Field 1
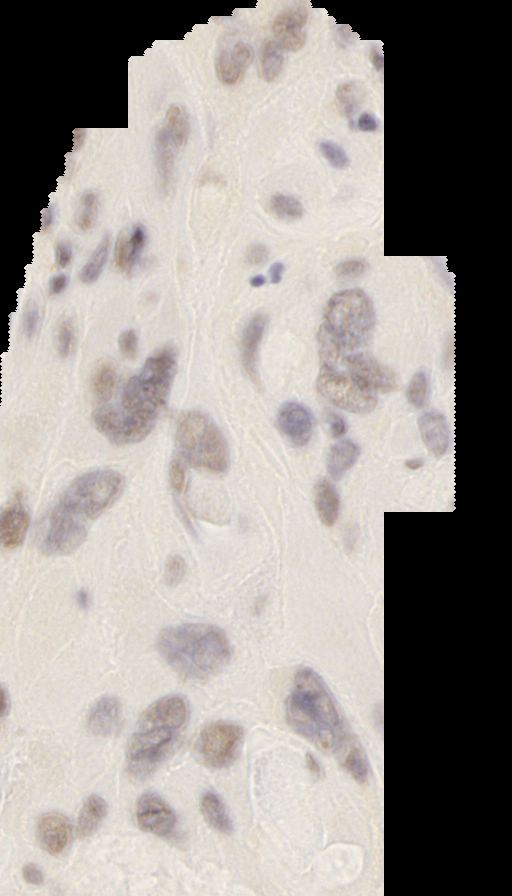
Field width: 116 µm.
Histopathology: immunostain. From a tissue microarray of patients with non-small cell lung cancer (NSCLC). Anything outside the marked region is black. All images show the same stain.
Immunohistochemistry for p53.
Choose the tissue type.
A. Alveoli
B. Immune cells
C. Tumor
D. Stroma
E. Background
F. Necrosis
C. Tumor
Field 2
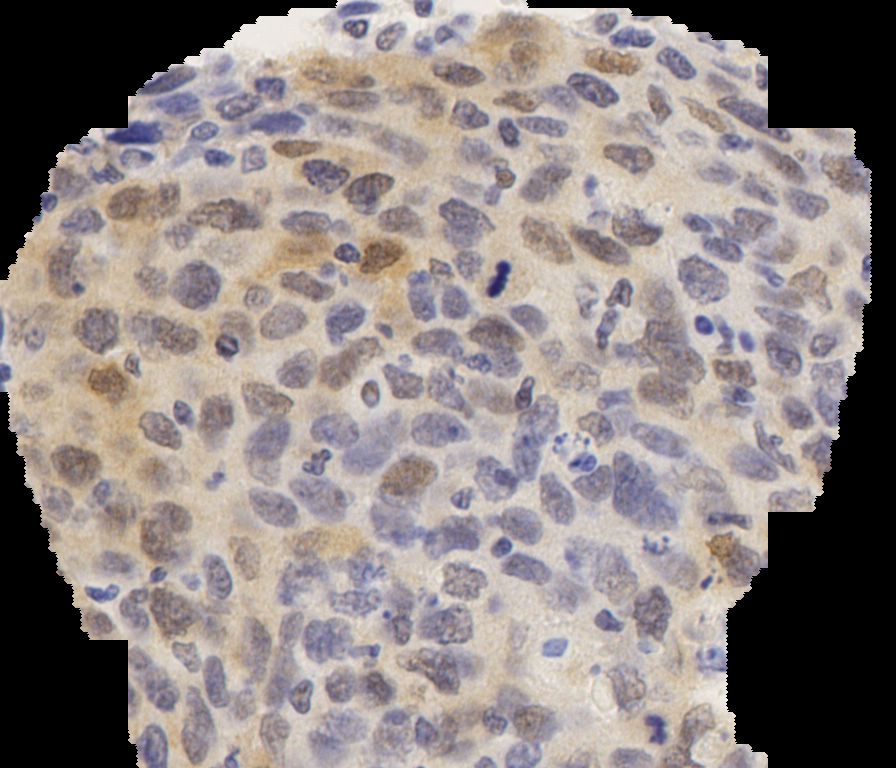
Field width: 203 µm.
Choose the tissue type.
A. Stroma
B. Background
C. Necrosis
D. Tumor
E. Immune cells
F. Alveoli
D. Tumor